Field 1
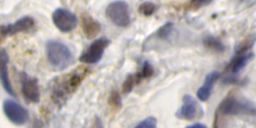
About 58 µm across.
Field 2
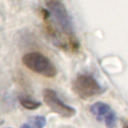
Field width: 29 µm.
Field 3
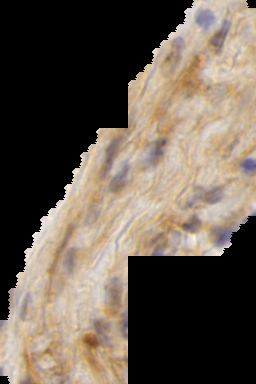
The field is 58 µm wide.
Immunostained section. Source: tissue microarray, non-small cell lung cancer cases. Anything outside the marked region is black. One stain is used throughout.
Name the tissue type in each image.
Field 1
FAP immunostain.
Alveolar tissue.
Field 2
Alveolar tissue.
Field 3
Stromal tissue.